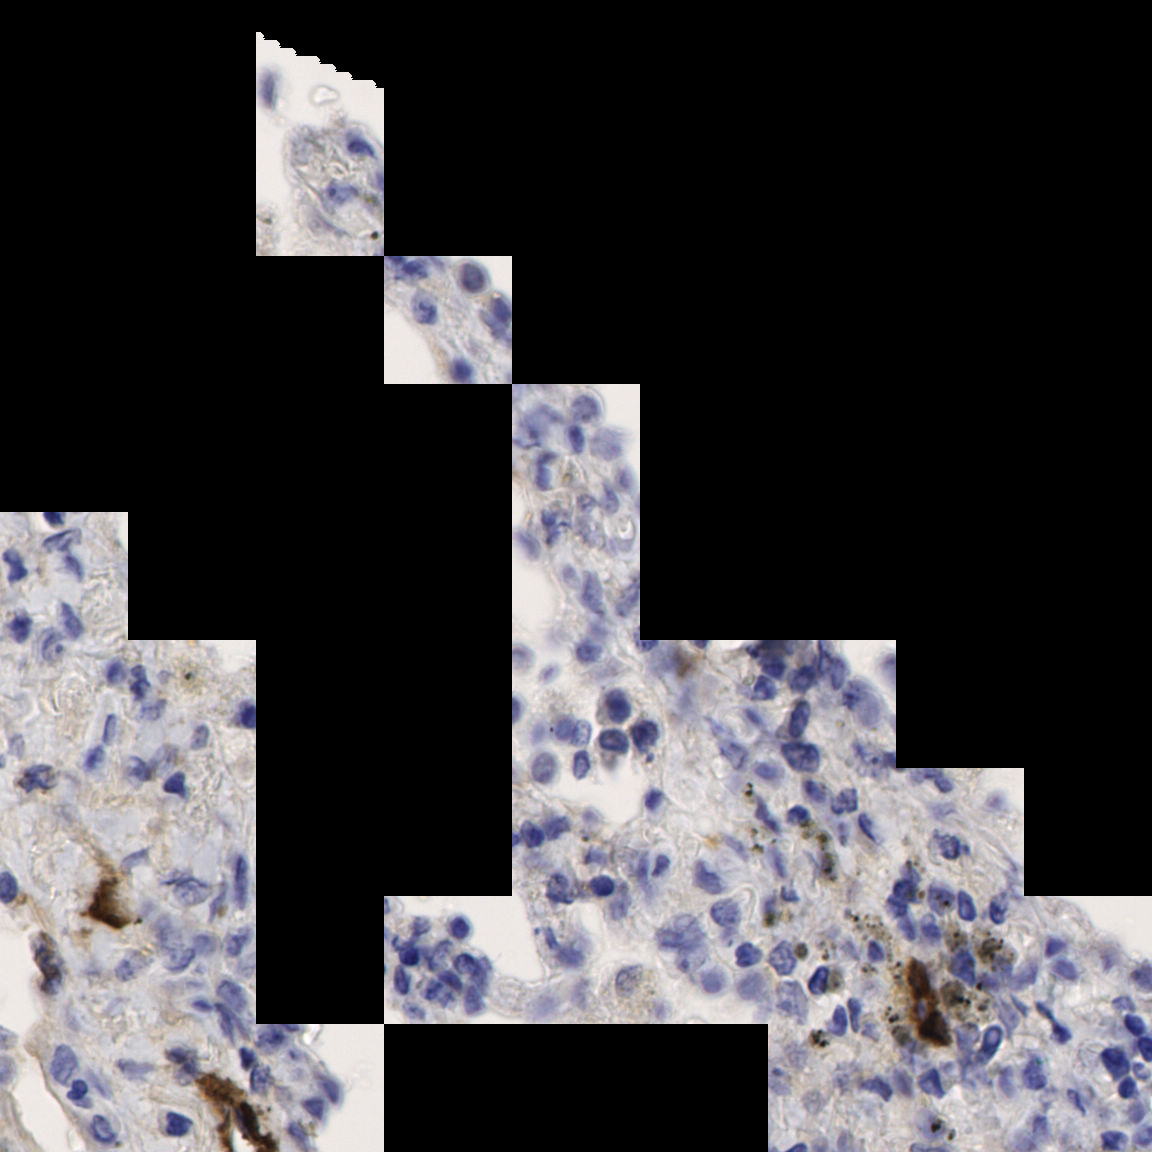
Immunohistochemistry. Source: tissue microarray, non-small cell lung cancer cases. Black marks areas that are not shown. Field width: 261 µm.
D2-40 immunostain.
Predominantly alveolar tissue.